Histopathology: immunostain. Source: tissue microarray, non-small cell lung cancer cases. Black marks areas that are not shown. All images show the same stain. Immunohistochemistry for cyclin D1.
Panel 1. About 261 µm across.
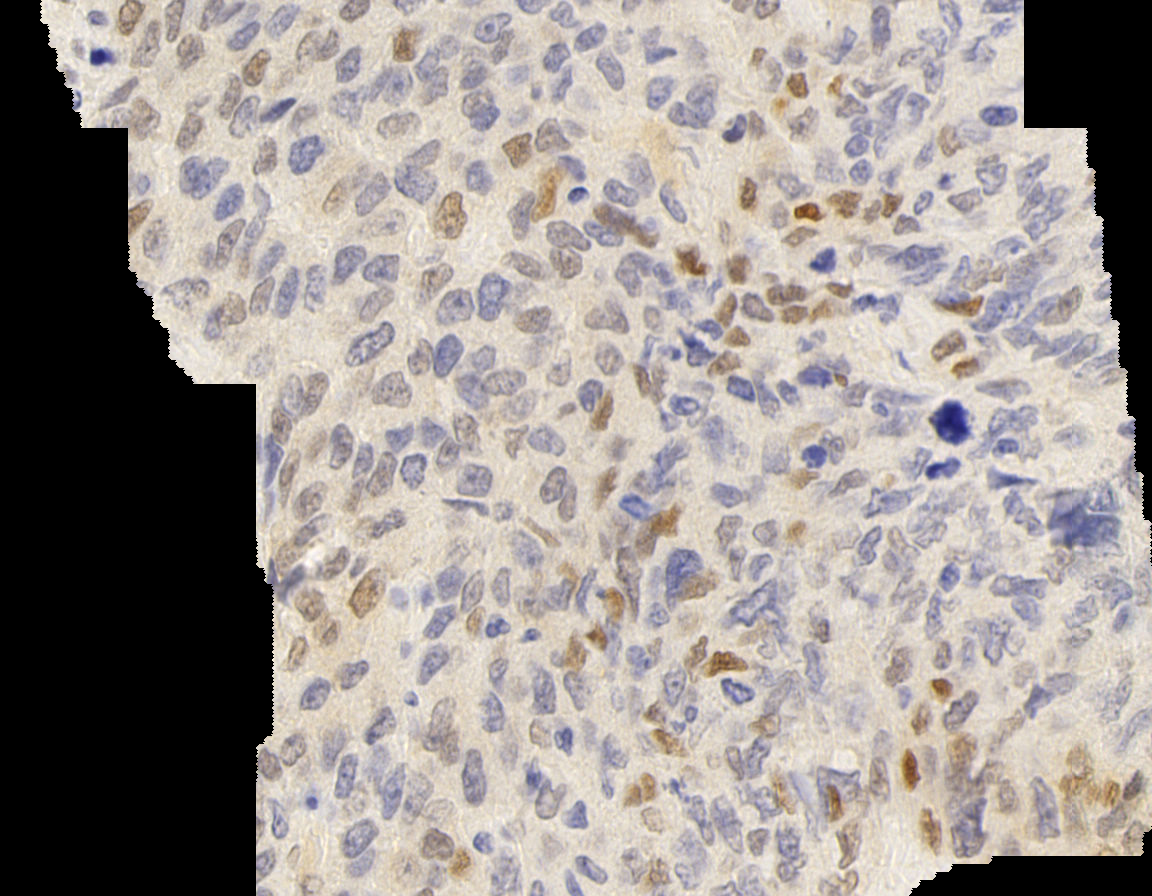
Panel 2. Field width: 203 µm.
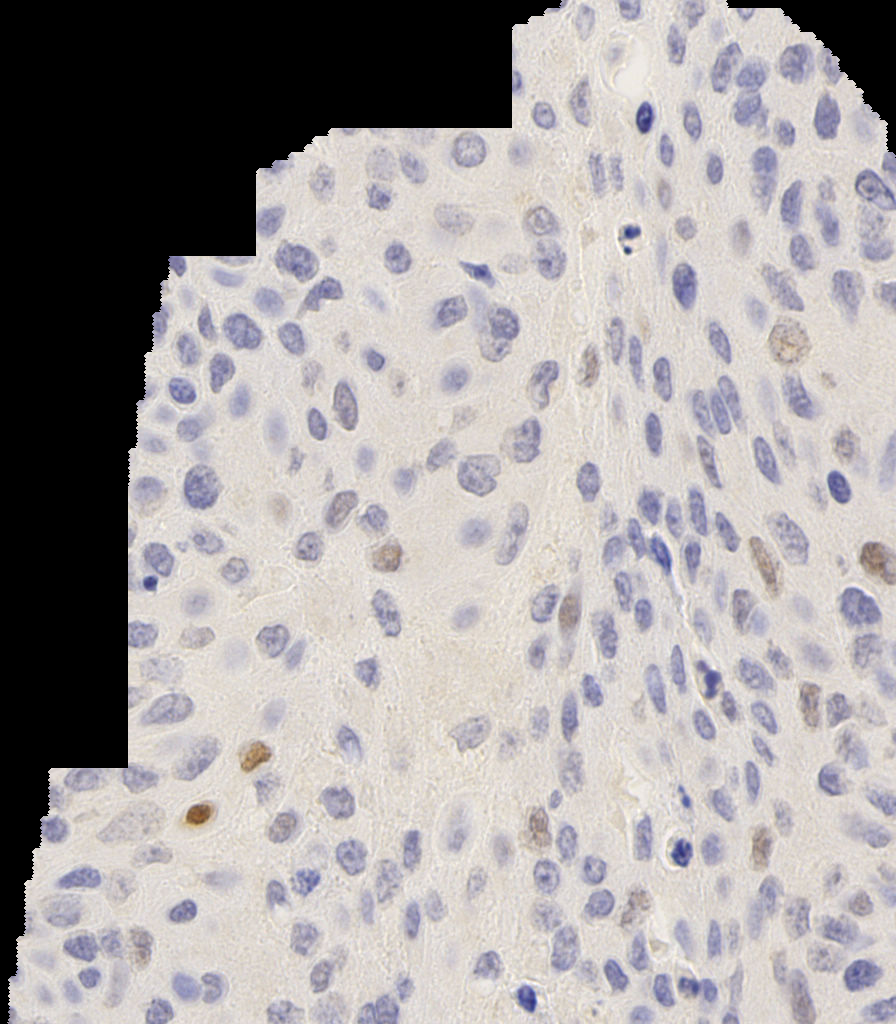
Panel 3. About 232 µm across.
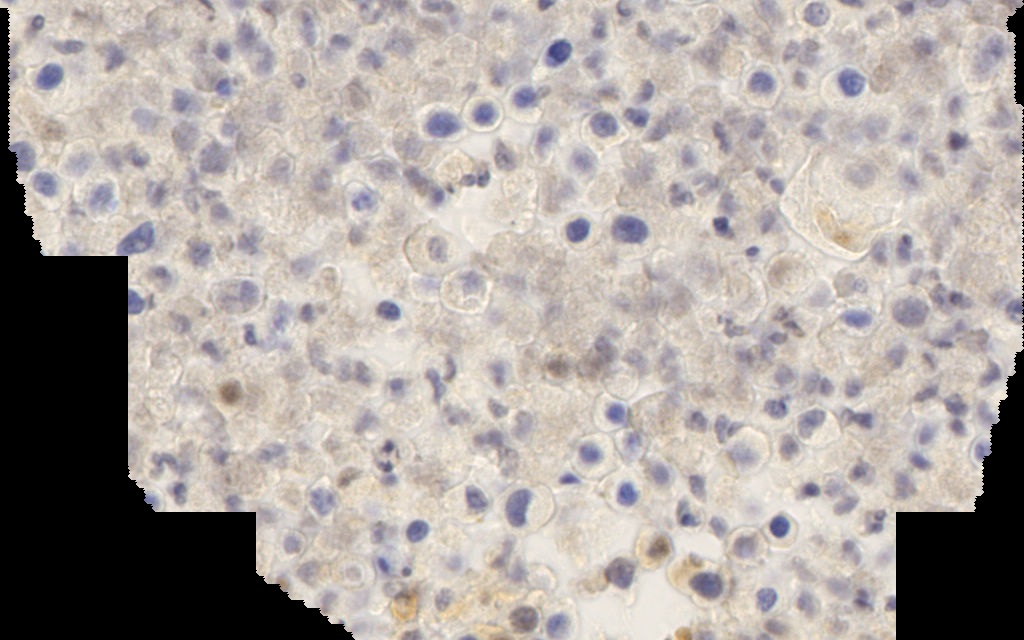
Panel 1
Tissue: tumor
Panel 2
Tissue: tumor
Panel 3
Tissue: necrosis